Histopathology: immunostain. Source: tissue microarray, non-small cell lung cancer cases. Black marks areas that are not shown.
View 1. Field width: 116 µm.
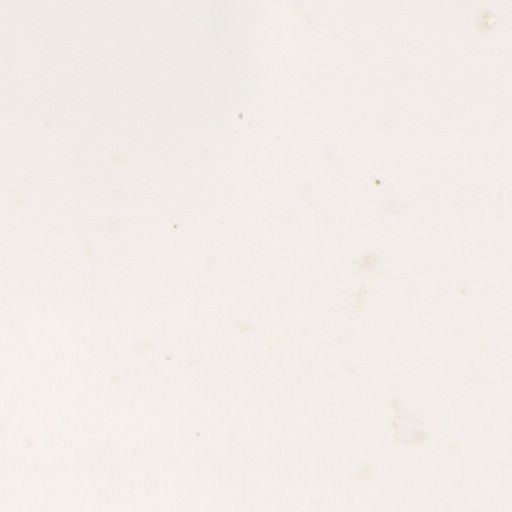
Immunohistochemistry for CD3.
{"tissue": "background"}
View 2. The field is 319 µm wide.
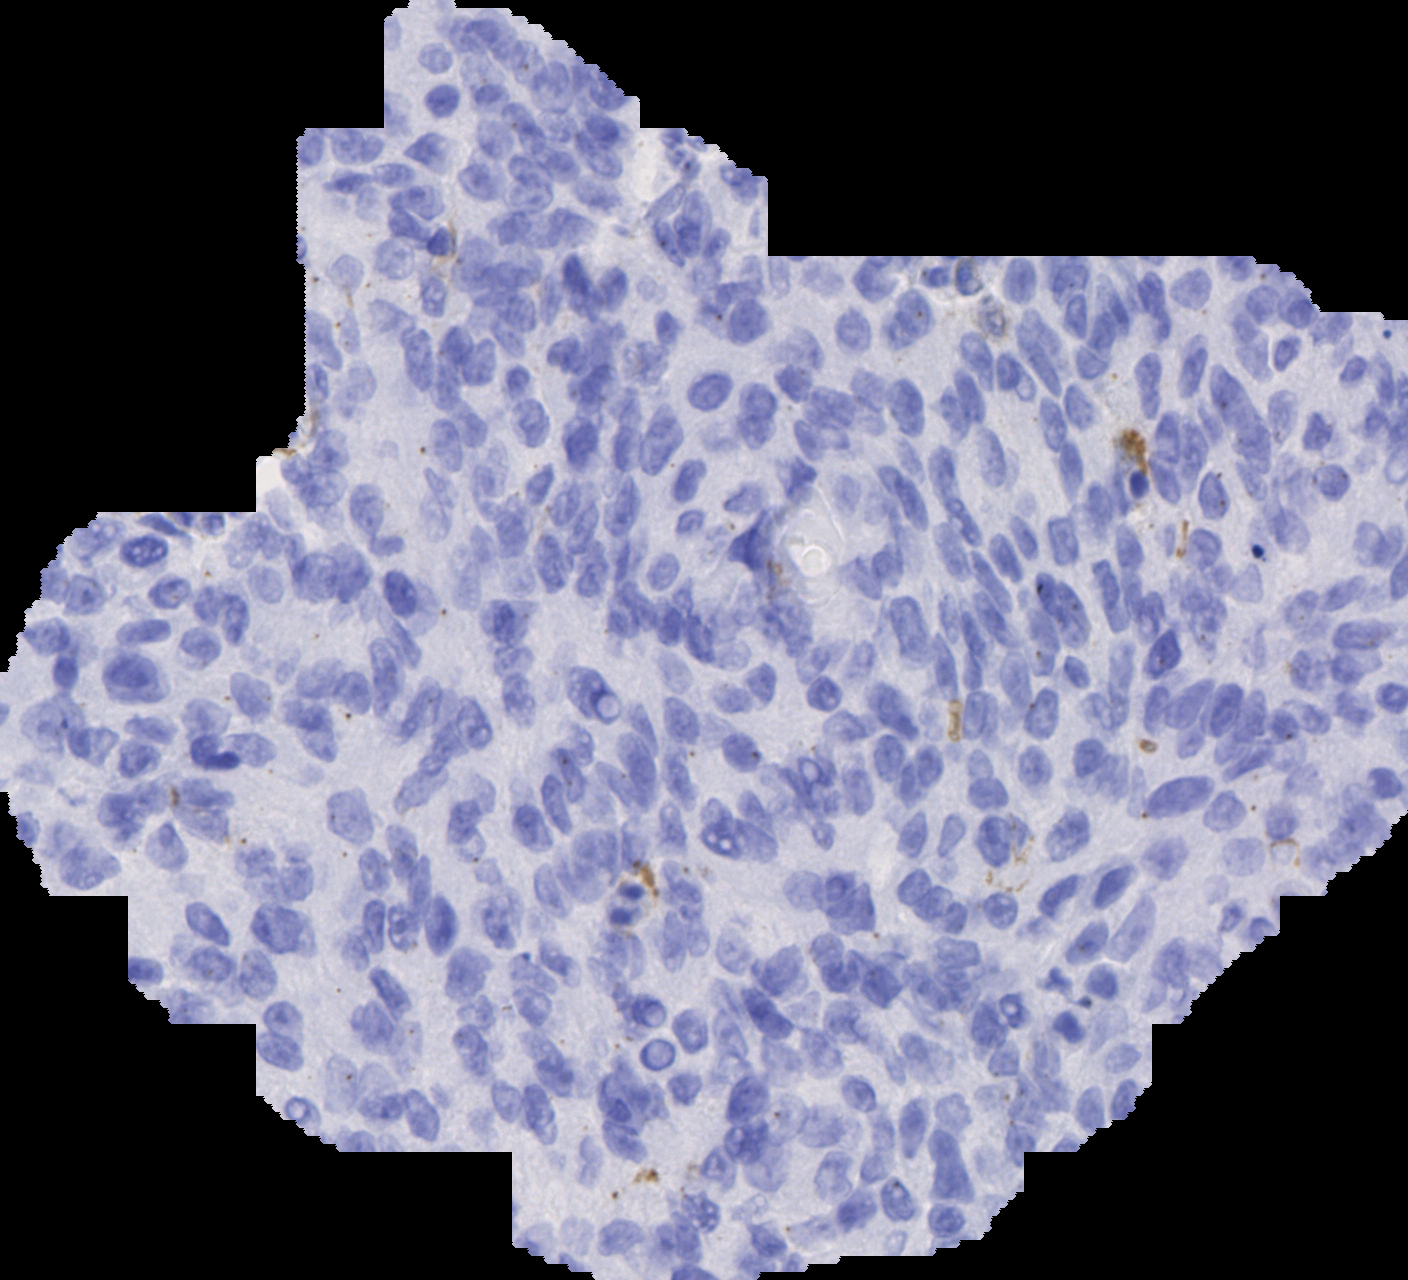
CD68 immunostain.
{"tissue": "tumor"}